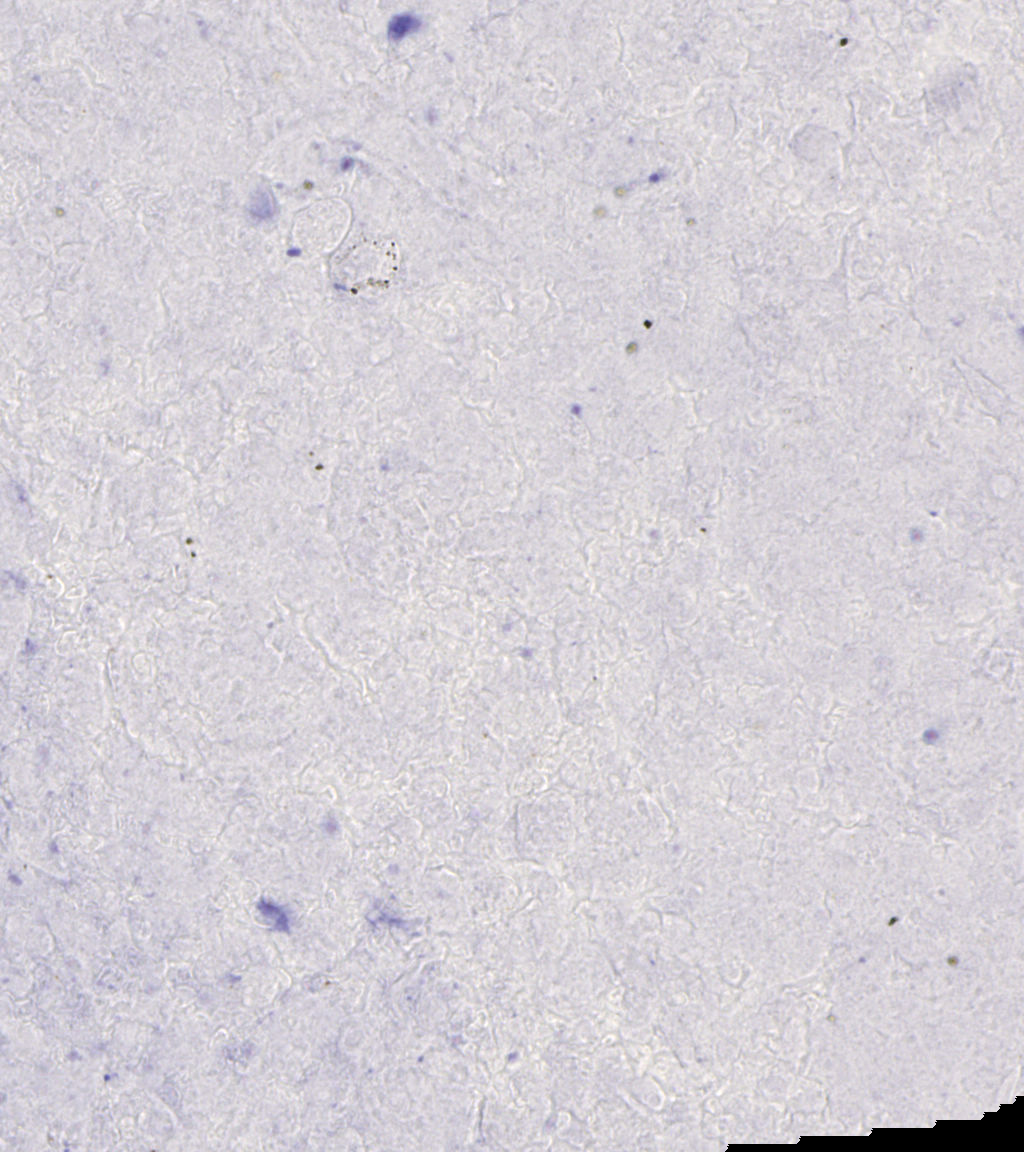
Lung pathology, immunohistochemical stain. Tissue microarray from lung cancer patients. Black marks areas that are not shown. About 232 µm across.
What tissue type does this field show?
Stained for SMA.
Necrosis.